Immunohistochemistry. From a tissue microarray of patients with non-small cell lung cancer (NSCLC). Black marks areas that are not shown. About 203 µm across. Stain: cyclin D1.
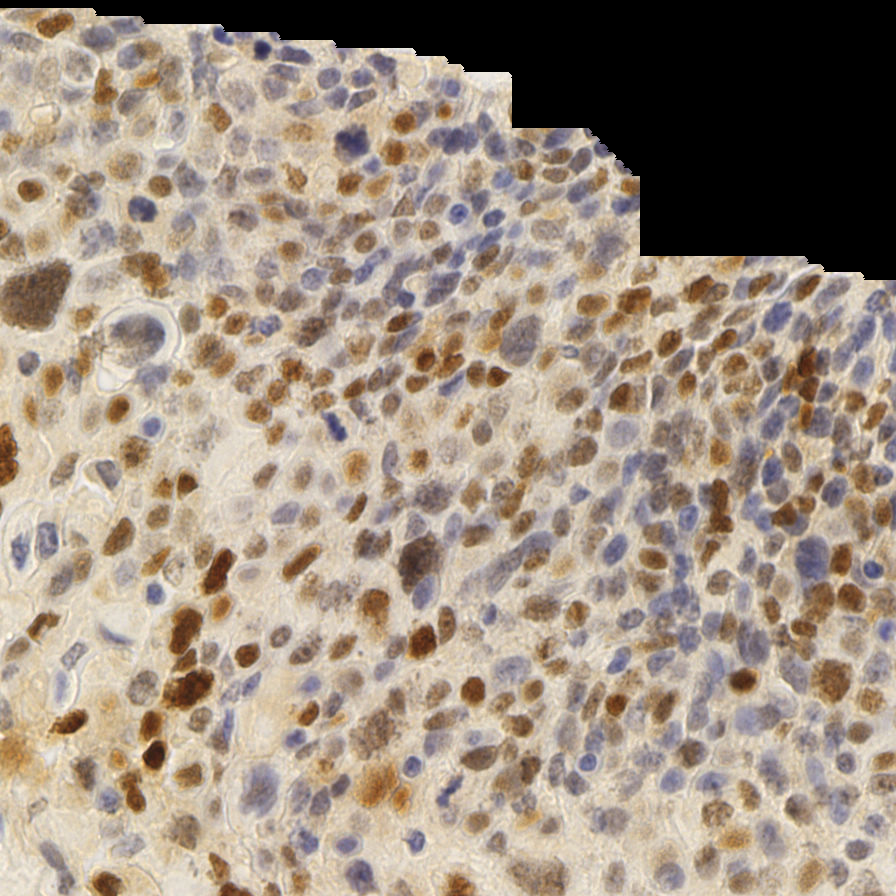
Tissue: tumor